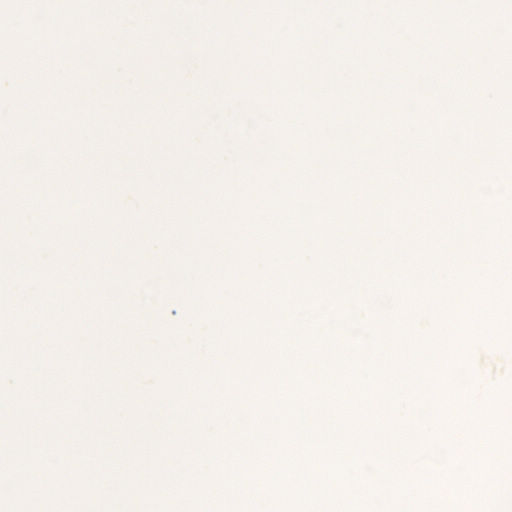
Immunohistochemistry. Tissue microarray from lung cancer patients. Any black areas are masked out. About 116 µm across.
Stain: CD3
Tissue: background